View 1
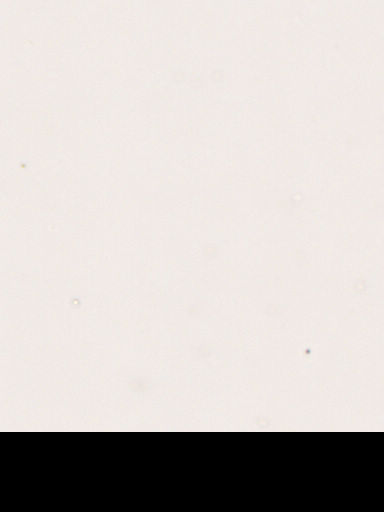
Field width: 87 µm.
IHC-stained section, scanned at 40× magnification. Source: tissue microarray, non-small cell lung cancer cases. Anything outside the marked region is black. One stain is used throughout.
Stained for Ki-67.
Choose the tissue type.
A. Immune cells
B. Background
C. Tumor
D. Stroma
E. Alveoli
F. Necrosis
B. Background
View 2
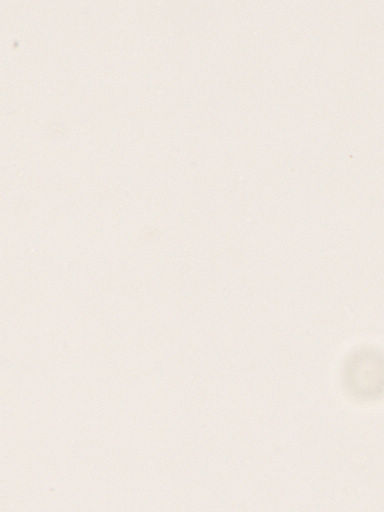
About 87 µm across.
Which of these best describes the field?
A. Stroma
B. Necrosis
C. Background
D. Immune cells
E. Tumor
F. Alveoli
C. Background